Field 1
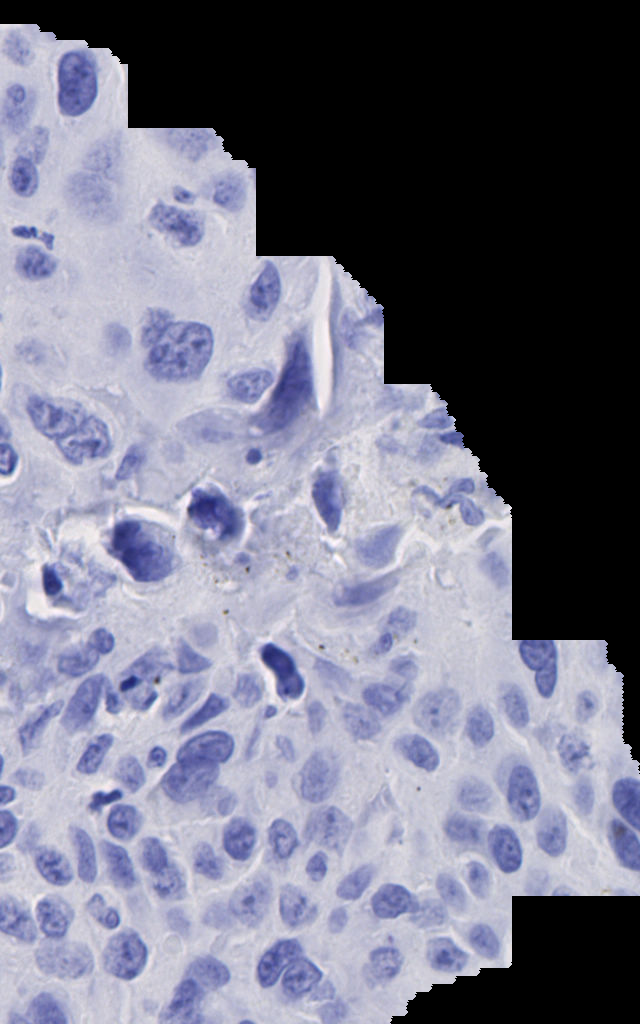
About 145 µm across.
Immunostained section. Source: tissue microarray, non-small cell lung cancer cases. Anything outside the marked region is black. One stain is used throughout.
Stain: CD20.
Tumor tissue.
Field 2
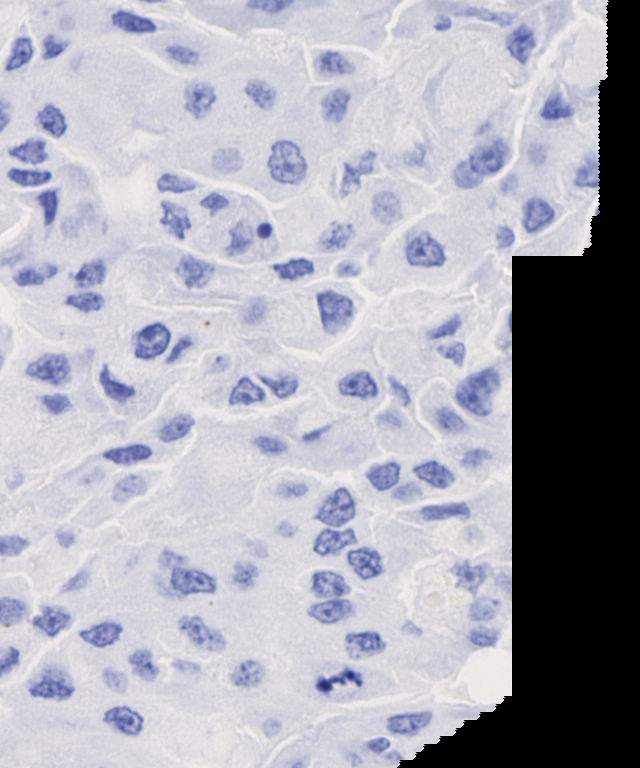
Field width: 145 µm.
Predominantly tumor tissue.